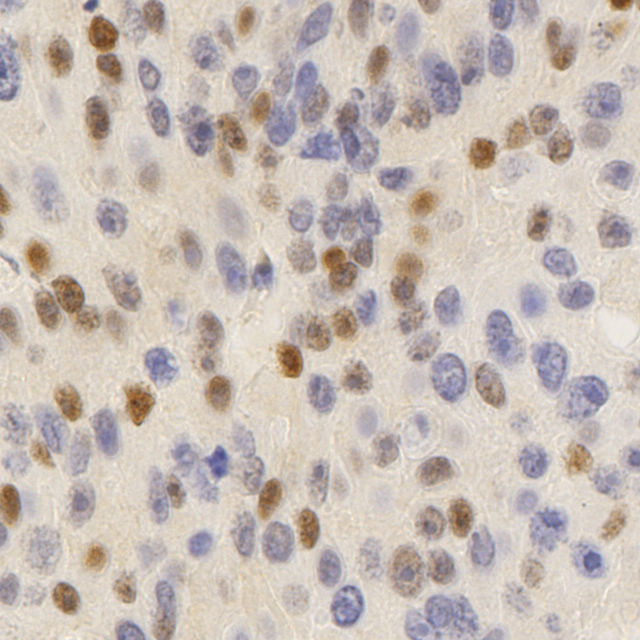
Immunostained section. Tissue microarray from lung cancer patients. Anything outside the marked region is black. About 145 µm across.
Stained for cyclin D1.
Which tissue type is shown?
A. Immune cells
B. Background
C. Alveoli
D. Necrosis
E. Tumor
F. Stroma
E. Tumor